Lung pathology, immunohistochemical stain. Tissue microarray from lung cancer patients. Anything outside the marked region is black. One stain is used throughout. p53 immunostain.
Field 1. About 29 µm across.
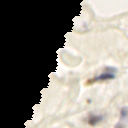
Tissue type: alveoli.
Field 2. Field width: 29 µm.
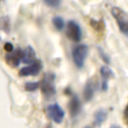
Alveoli.